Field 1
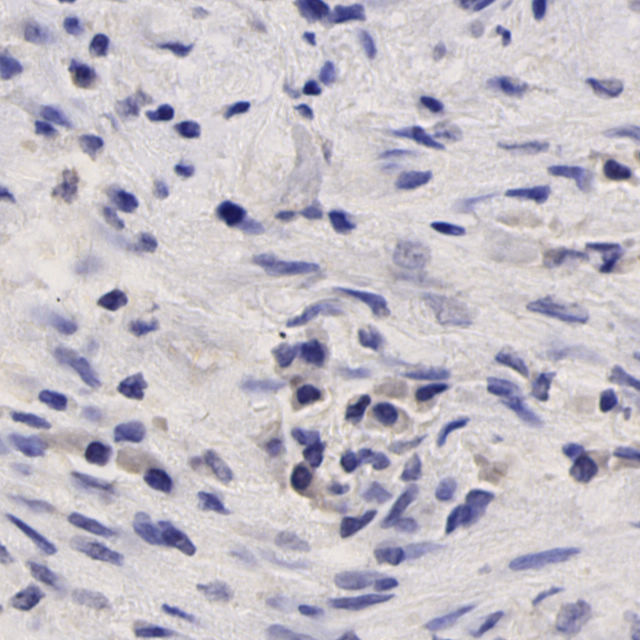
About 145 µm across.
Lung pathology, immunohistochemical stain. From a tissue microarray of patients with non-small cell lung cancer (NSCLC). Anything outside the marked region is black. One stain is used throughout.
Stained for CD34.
Stroma.
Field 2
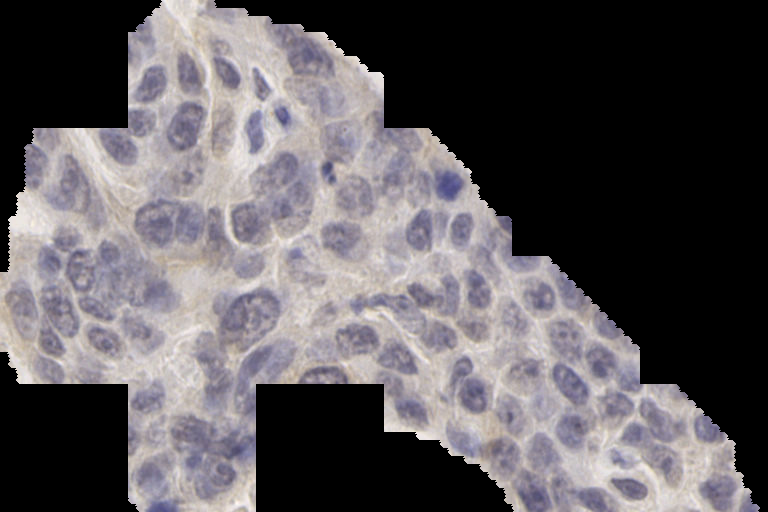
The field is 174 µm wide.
The field consists mainly of tumor.
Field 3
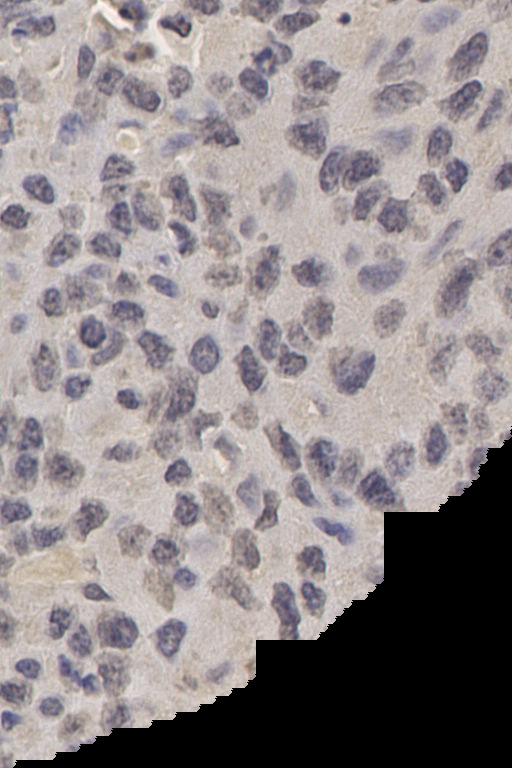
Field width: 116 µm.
The region was marked as tumor.
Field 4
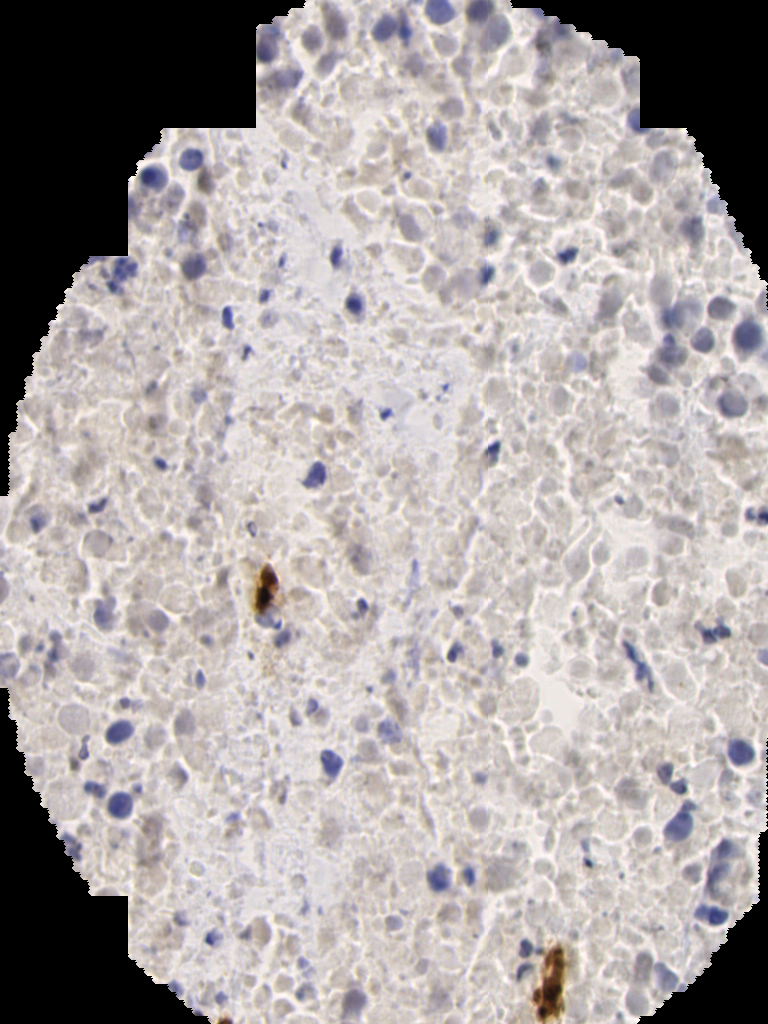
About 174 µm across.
The field consists mainly of necrosis.
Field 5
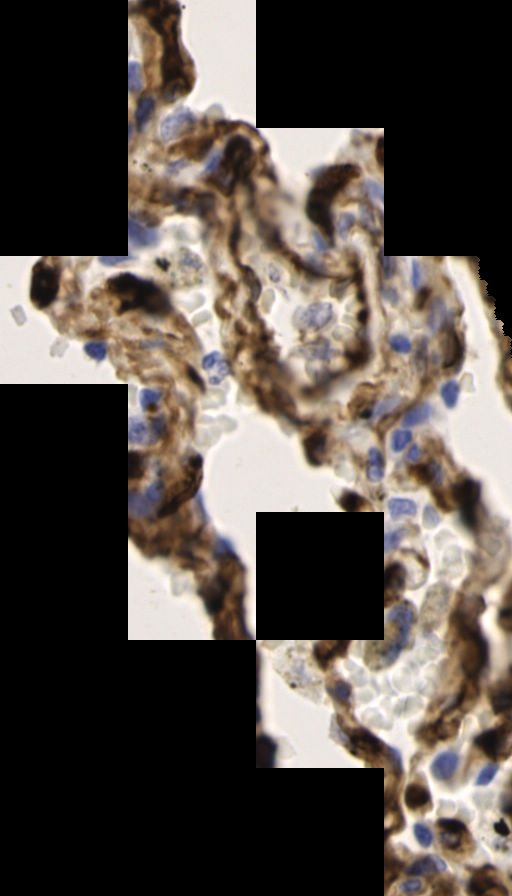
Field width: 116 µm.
The field consists mainly of alveolar tissue.